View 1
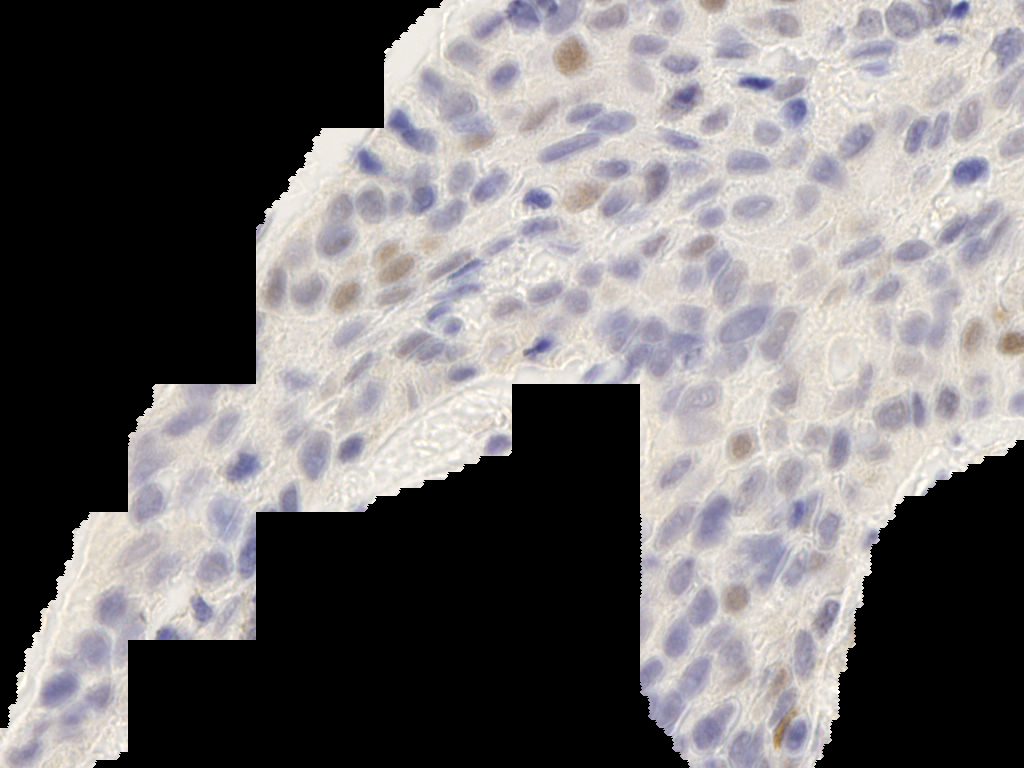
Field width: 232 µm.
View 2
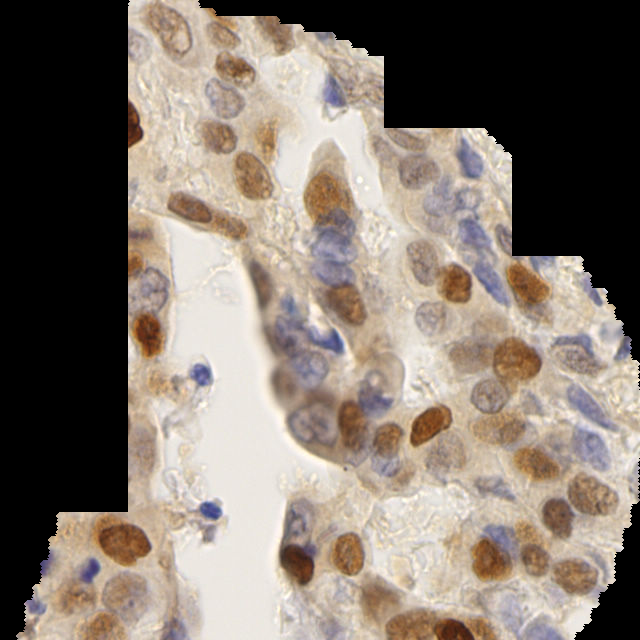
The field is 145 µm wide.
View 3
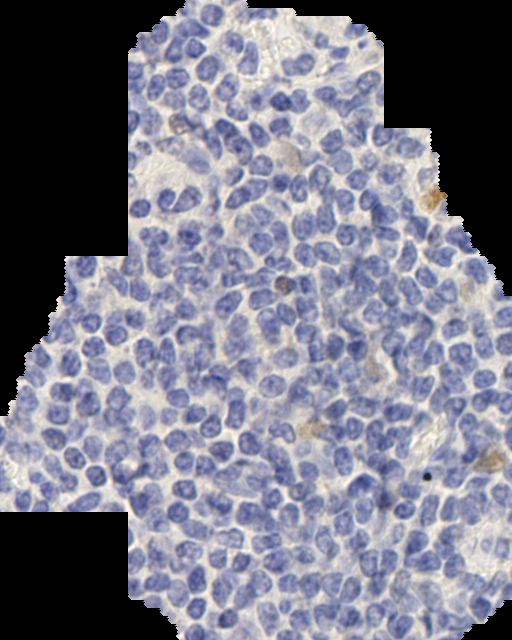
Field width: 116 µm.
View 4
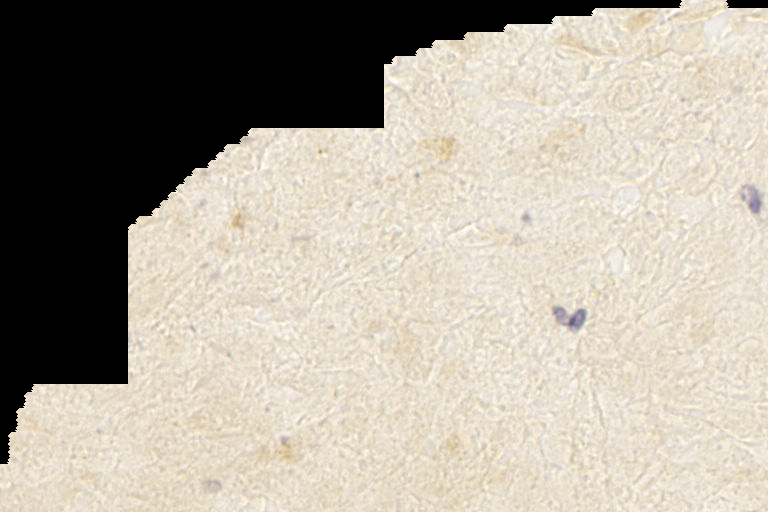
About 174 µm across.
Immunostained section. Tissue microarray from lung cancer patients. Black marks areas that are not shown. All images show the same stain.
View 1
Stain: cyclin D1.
Predominantly tumor tissue.
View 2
The field consists mainly of tumor tissue.
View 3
Immune cells.
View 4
Tissue type: necrosis.